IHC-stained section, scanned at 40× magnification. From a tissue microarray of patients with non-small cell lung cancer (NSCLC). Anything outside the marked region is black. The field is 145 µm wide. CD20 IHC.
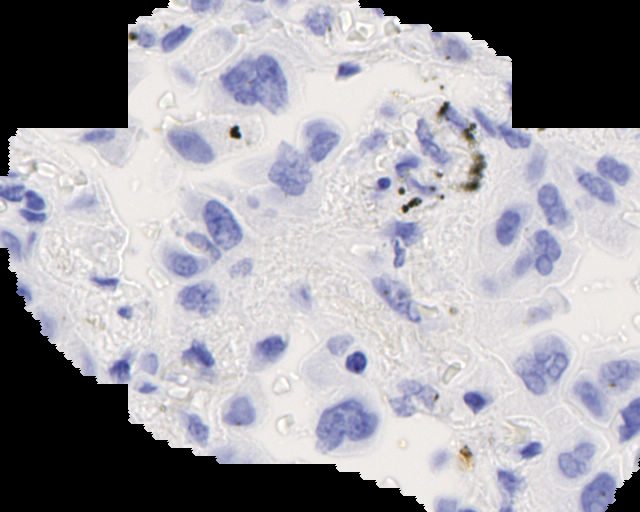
Tissue: tumor